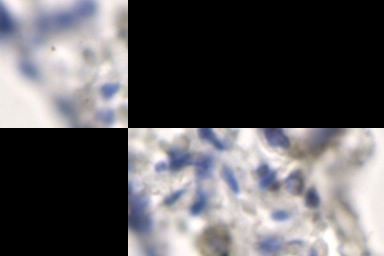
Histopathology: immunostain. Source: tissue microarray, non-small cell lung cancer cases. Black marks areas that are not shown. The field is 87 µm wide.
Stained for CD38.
Alveoli.